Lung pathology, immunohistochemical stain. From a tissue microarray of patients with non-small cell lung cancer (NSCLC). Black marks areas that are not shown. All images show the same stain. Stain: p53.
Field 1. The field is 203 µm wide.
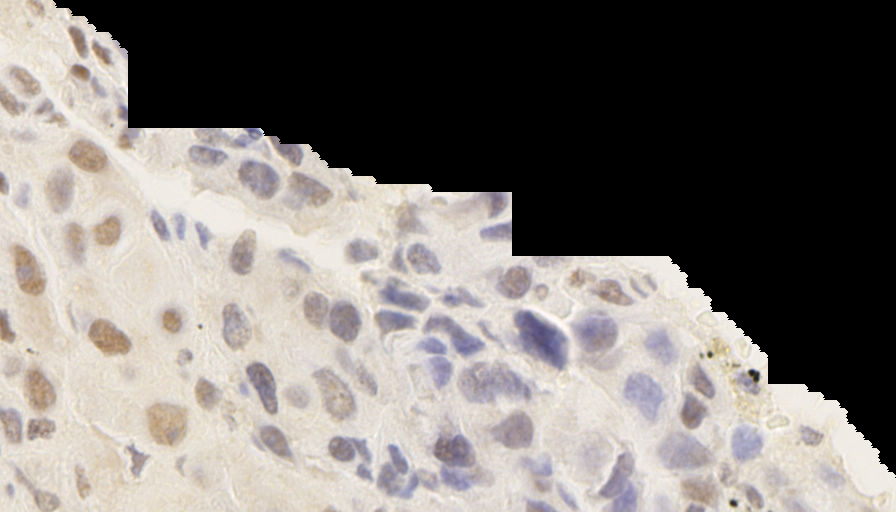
Tissue type: tumor.
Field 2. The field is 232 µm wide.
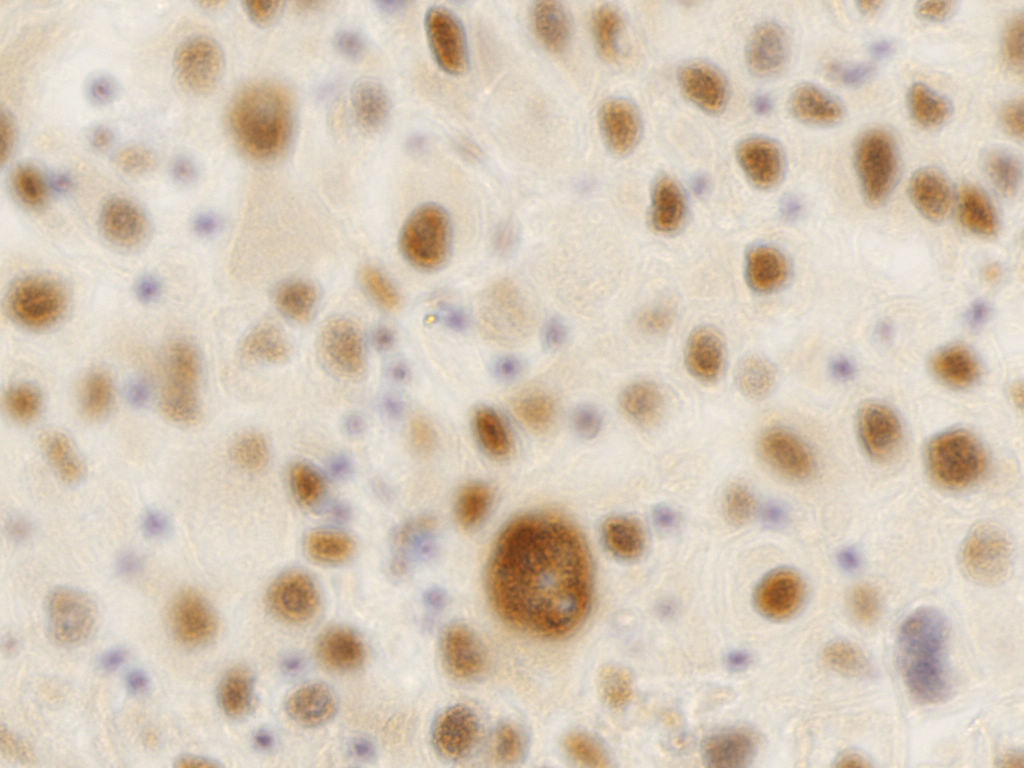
Predominantly tumor.
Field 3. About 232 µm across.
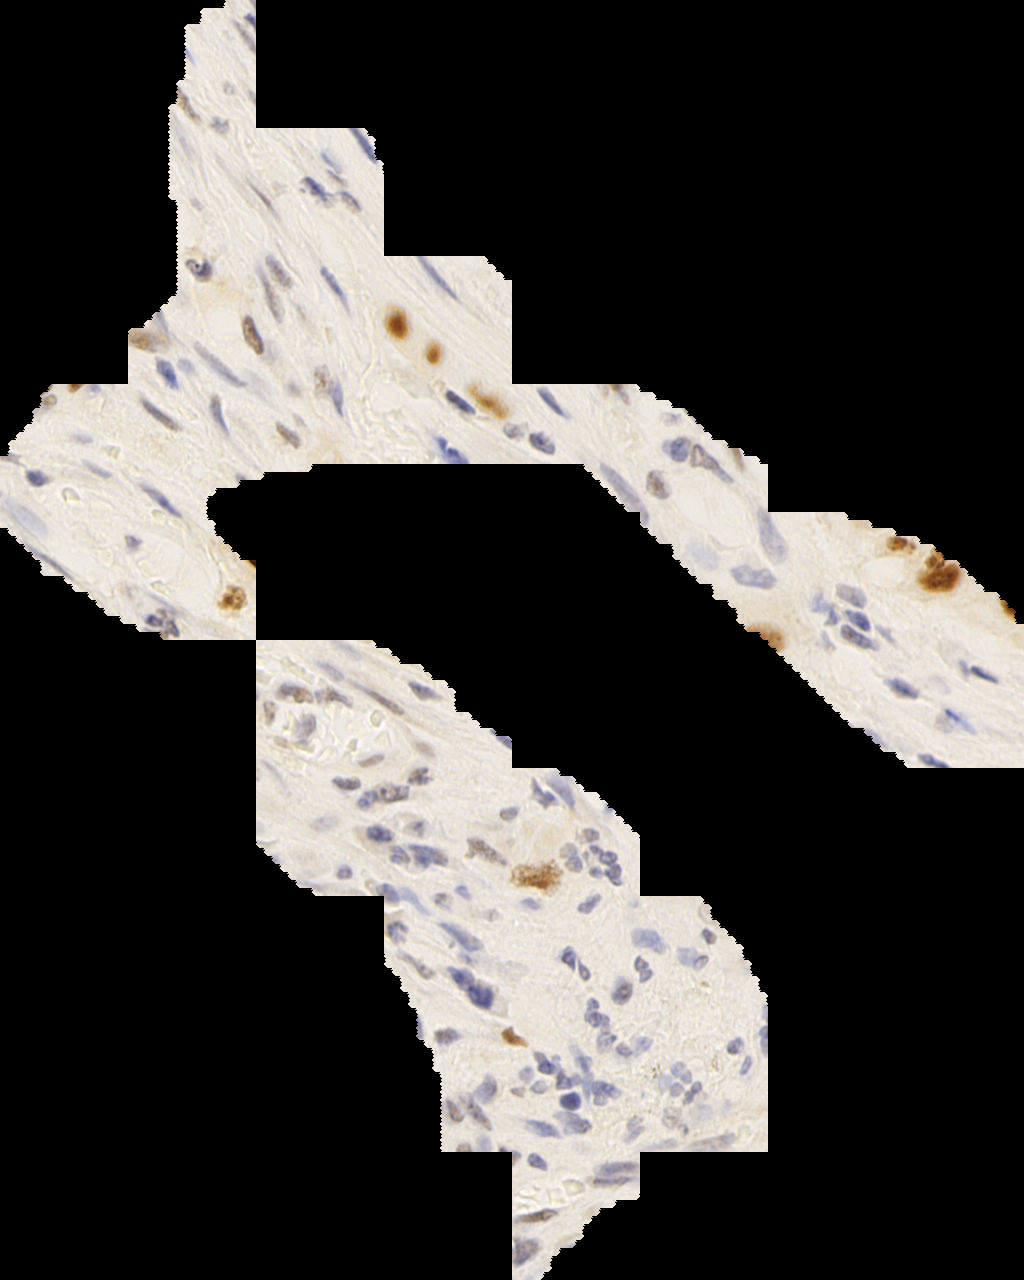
Predominantly stromal tissue.